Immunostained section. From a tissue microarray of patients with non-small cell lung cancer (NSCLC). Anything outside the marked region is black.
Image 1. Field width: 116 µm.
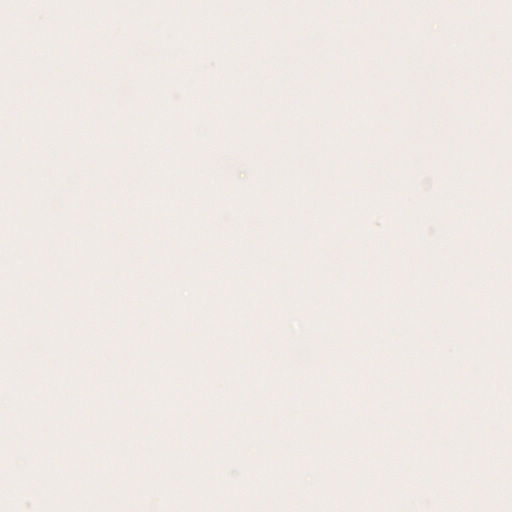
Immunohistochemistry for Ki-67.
Tissue type: background.
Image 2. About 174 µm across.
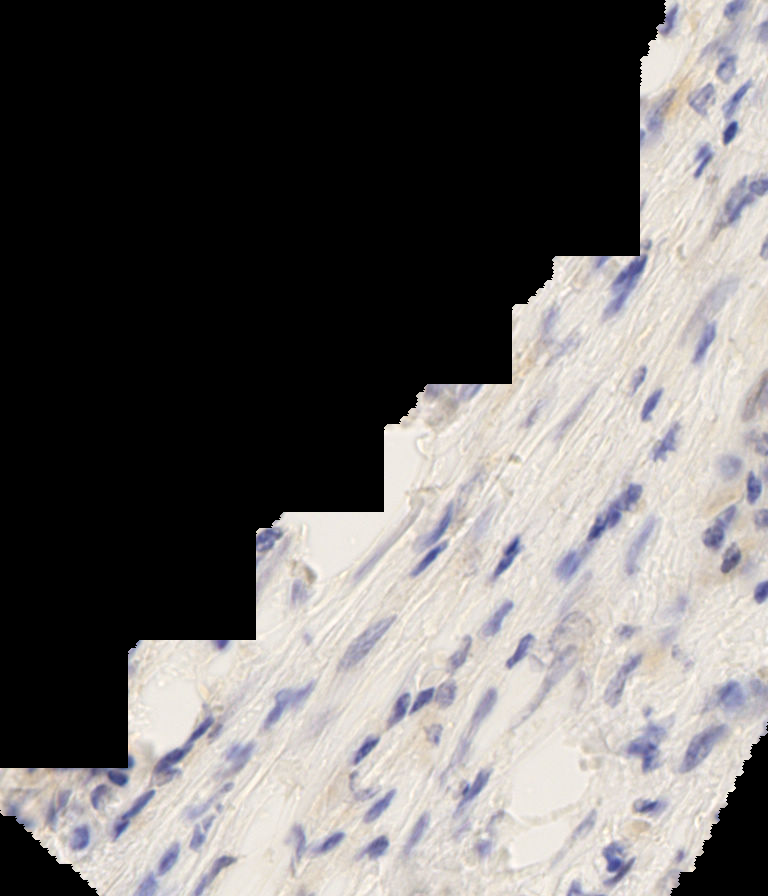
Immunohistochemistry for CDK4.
The field consists mainly of stroma.
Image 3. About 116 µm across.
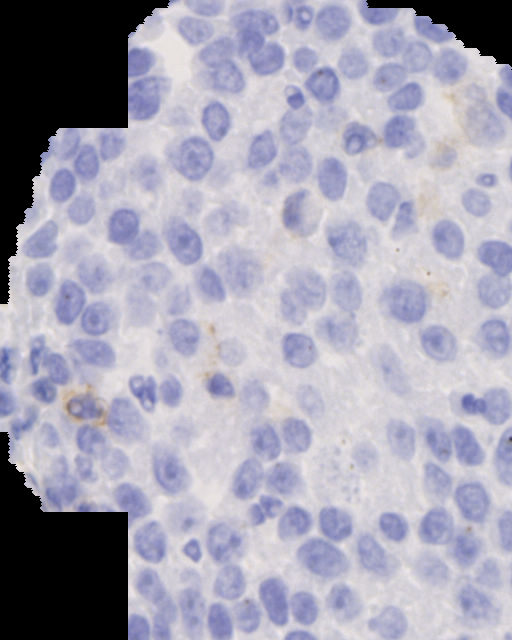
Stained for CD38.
The field consists mainly of tumor cells.